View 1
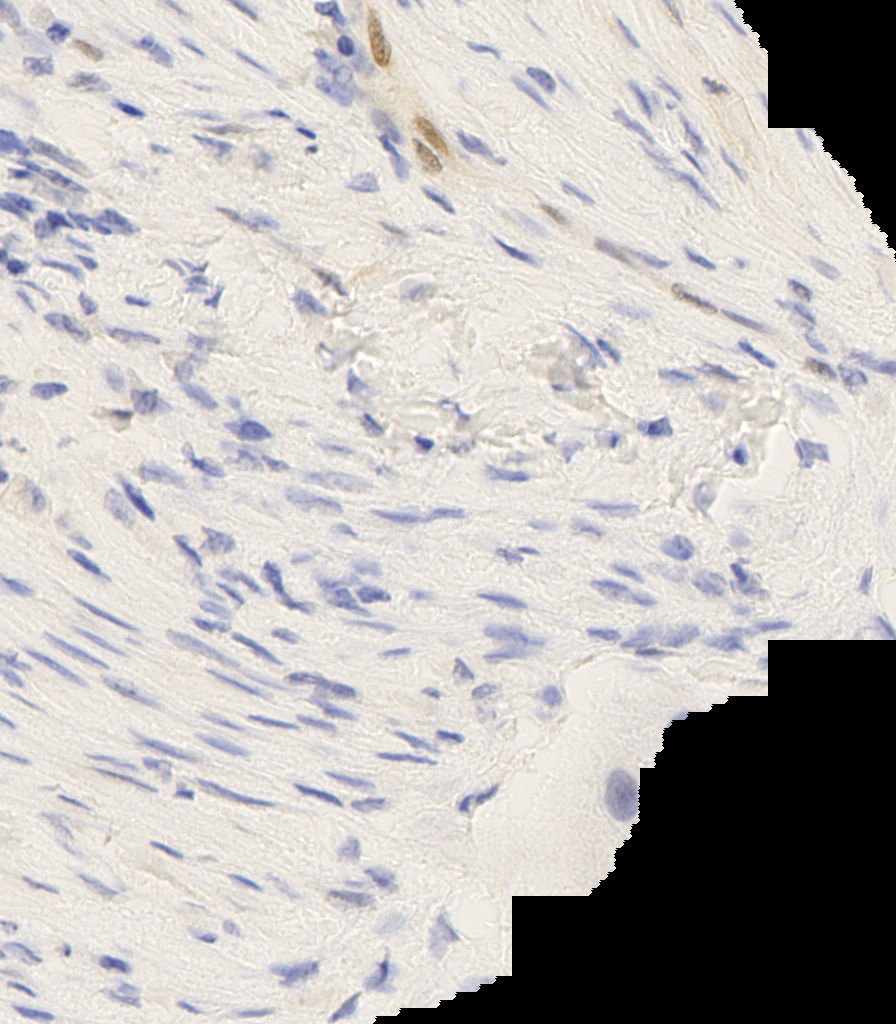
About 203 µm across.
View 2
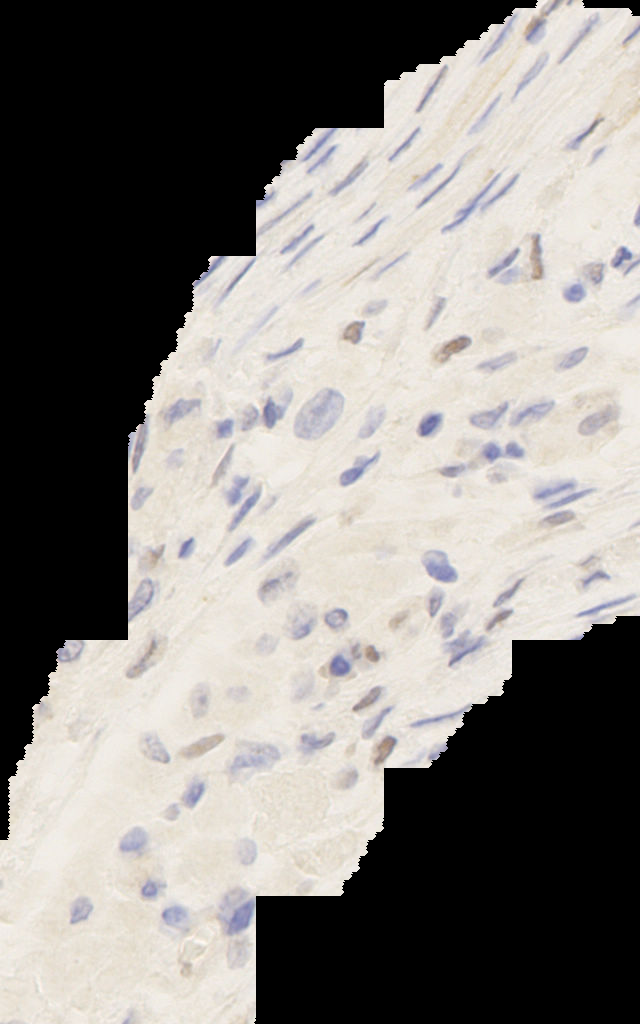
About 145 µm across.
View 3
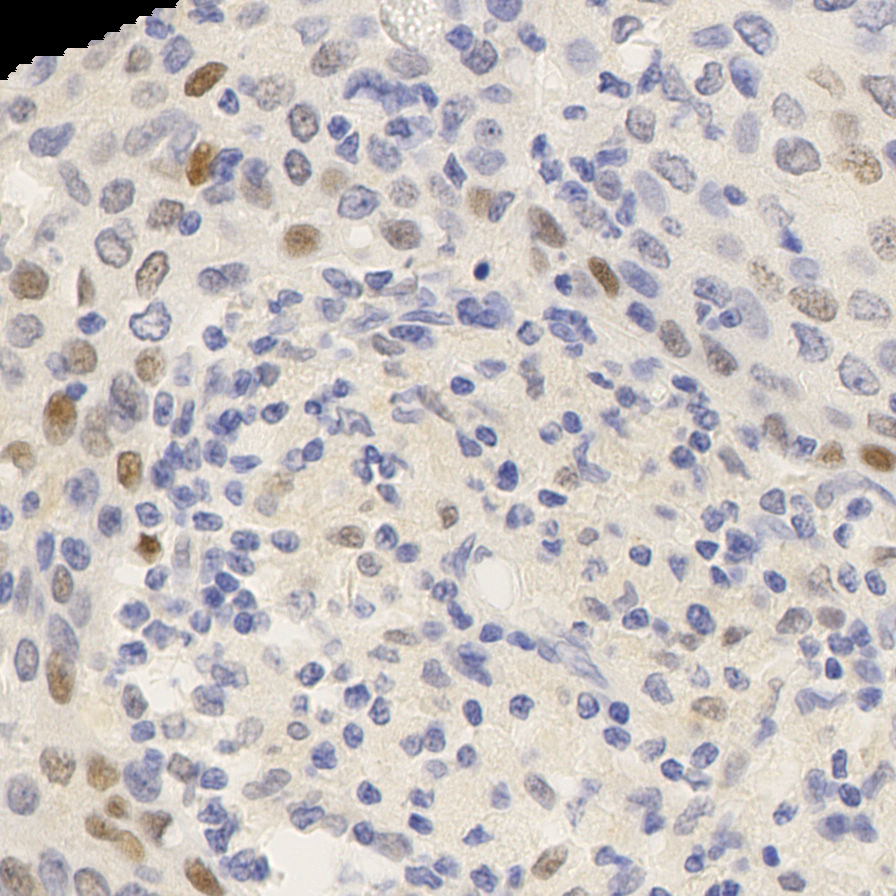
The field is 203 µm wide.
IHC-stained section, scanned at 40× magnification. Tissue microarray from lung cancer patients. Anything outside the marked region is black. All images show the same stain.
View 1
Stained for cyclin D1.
This field shows stroma.
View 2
The region was marked as stroma.
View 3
This field shows tumor cells.